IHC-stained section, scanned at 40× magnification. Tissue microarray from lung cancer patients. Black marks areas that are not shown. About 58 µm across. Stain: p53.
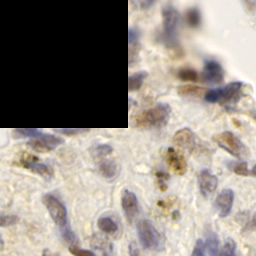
Tissue: alveoli